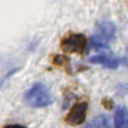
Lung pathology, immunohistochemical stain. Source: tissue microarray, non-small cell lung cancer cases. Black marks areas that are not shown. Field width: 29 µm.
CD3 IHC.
This field shows alveoli.